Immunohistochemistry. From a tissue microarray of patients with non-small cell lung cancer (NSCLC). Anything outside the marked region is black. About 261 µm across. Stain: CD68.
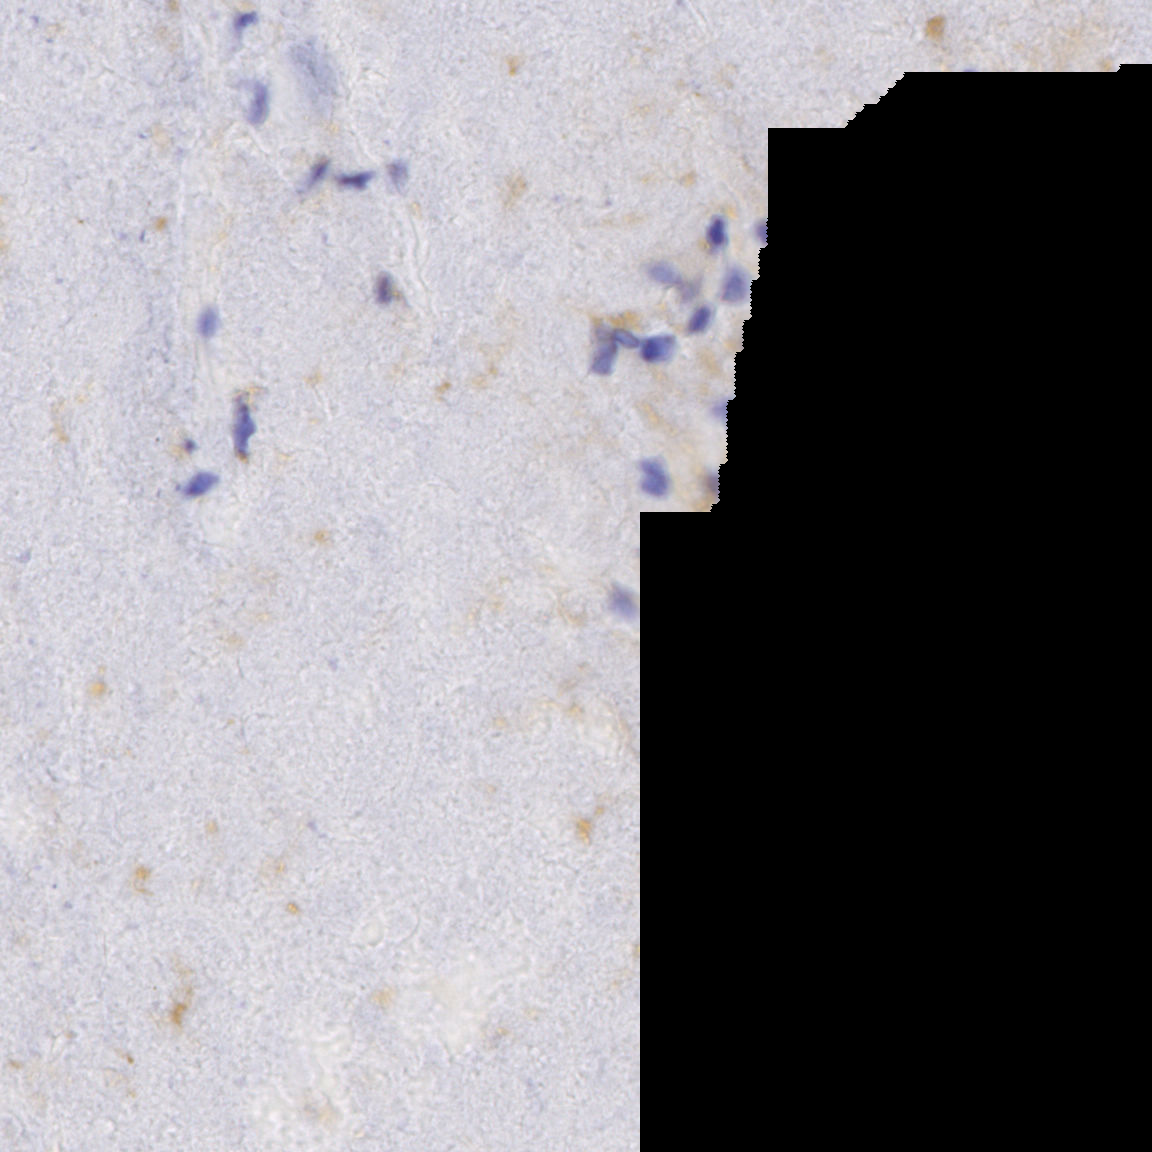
Necrosis.